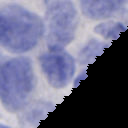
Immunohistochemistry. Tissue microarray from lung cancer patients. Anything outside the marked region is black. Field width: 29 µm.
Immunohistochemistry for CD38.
This field shows tumor cells.